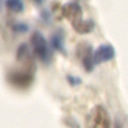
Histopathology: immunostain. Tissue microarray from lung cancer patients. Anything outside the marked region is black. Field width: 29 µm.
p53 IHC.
{"tissue": "alveoli"}